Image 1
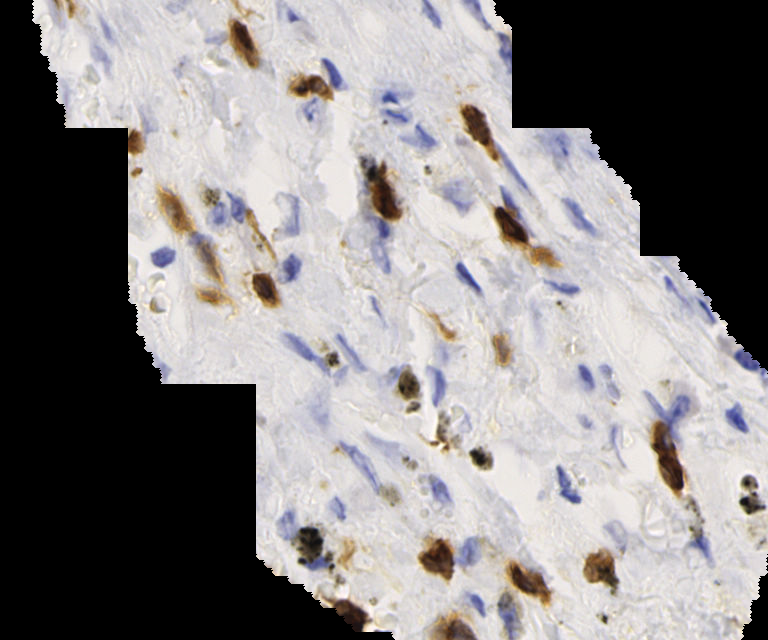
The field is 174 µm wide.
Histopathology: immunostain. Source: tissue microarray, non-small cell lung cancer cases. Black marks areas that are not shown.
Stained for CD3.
Predominantly stromal tissue.
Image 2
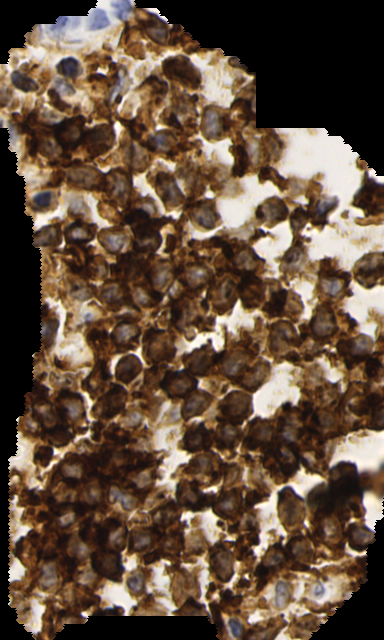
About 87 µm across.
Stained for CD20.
This field shows immune cells.